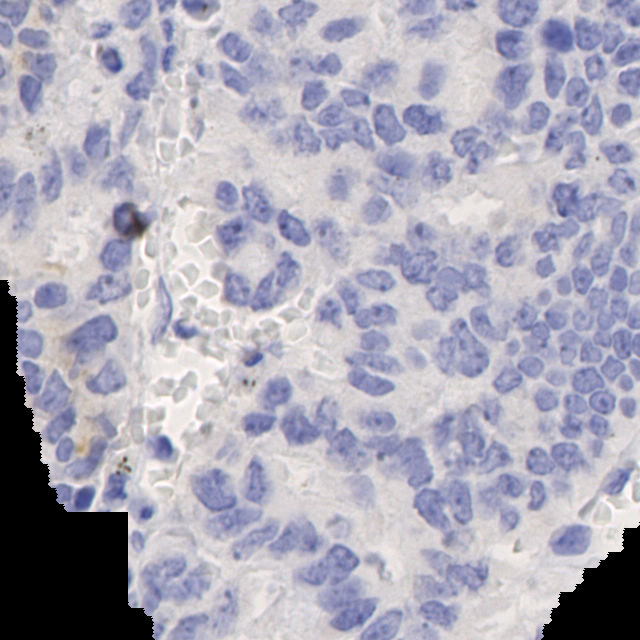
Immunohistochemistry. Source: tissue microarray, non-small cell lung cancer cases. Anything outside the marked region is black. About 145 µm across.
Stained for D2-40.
The field consists mainly of tumor cells.